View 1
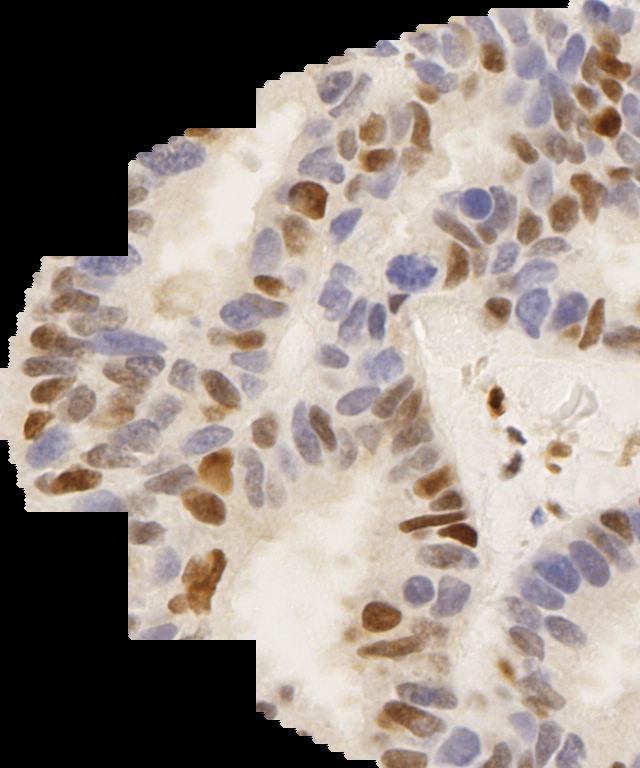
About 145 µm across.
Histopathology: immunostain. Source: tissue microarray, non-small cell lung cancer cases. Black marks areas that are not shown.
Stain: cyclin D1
Tissue: tumor
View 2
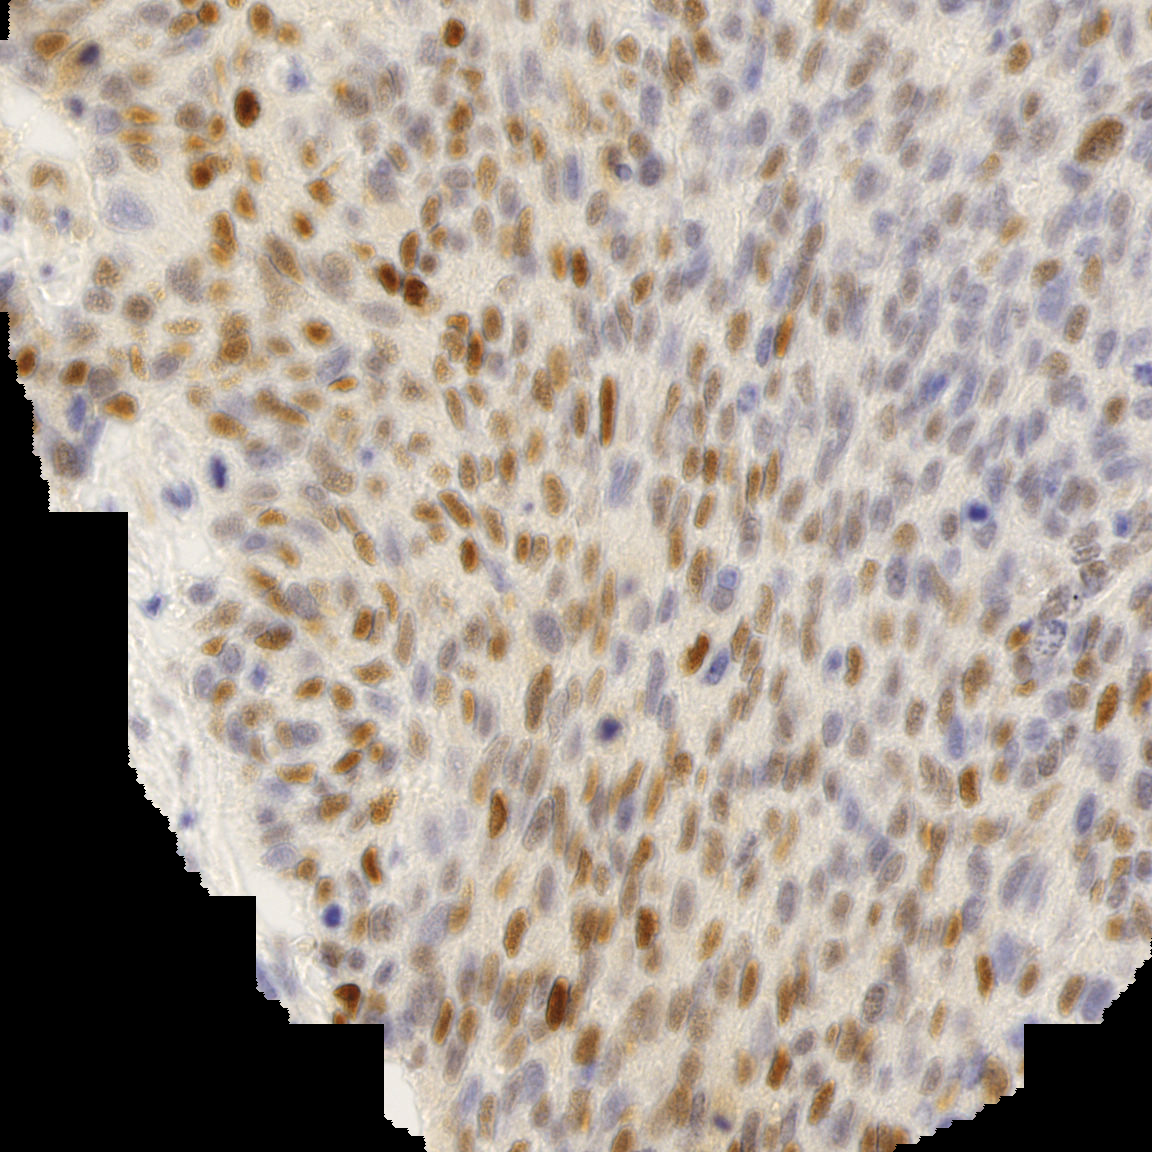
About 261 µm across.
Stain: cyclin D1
Tissue: tumor
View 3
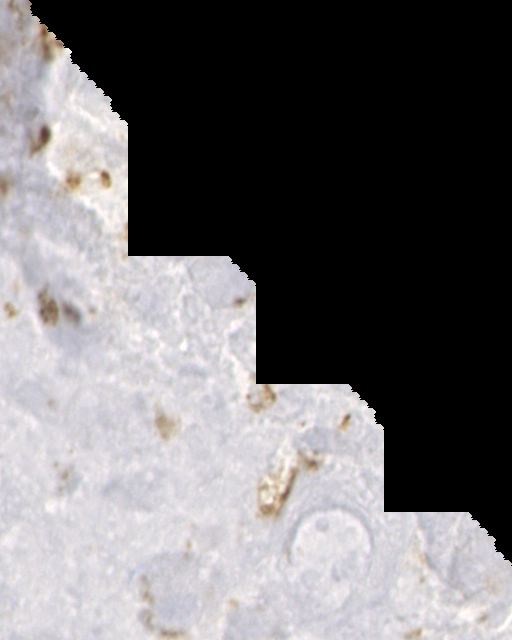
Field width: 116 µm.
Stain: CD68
Tissue: necrosis